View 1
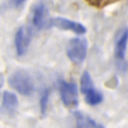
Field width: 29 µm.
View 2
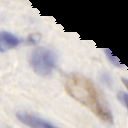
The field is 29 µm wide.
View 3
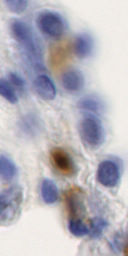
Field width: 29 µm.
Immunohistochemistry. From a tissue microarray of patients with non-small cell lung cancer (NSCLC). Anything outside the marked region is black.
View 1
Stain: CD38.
Predominantly alveoli.
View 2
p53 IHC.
Stromal tissue.
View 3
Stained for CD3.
Tissue type: alveoli.